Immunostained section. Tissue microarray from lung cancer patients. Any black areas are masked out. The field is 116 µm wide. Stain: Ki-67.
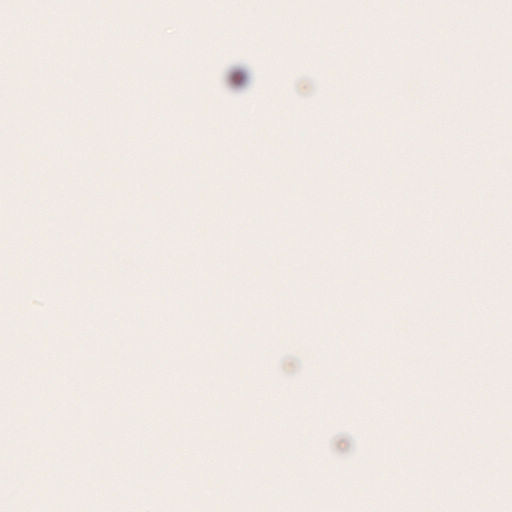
Tissue: background